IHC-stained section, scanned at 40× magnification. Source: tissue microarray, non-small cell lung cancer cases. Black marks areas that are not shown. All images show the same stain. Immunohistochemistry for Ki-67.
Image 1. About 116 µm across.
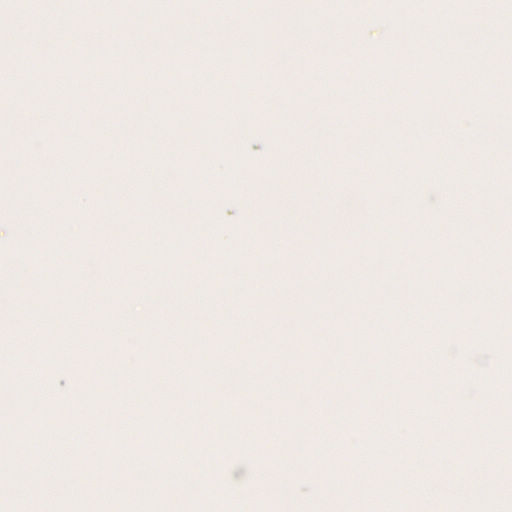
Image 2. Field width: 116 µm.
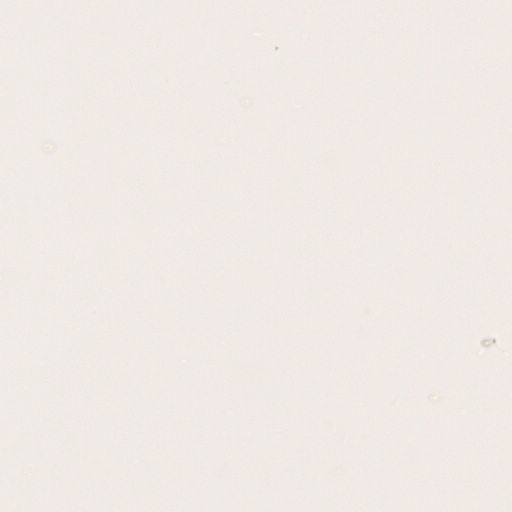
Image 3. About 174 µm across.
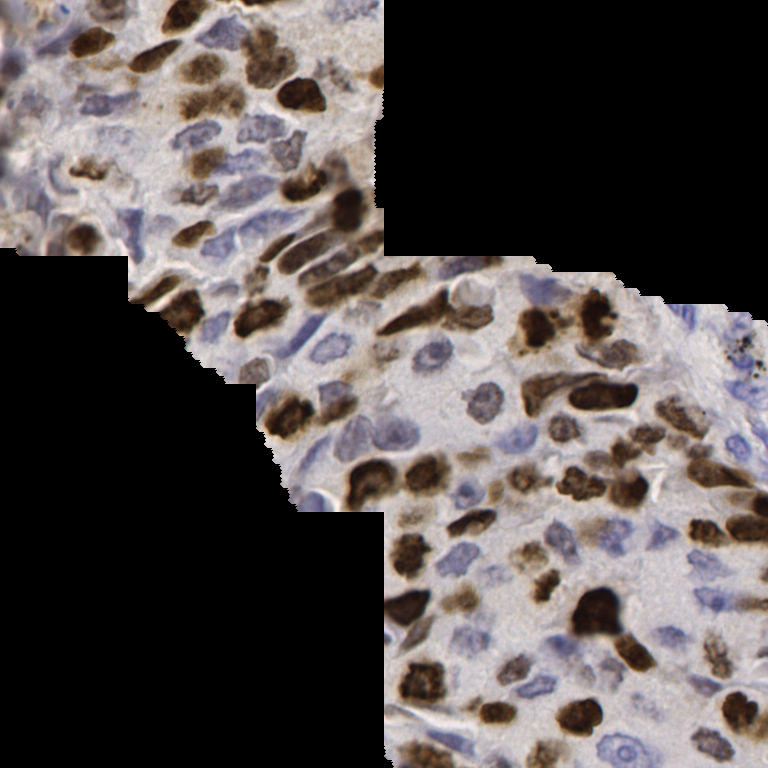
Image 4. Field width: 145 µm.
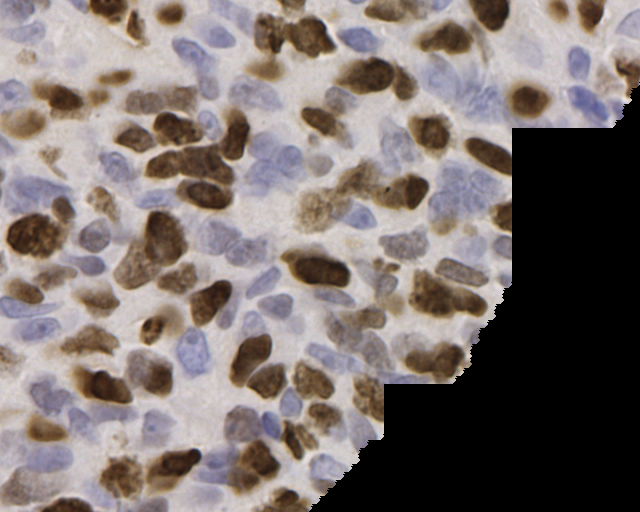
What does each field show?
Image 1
Background.
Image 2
Background.
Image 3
Tumor cells.
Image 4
Tumor cells.